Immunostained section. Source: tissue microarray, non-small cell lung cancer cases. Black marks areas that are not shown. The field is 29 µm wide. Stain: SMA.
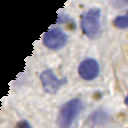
Predominantly alveolar tissue.